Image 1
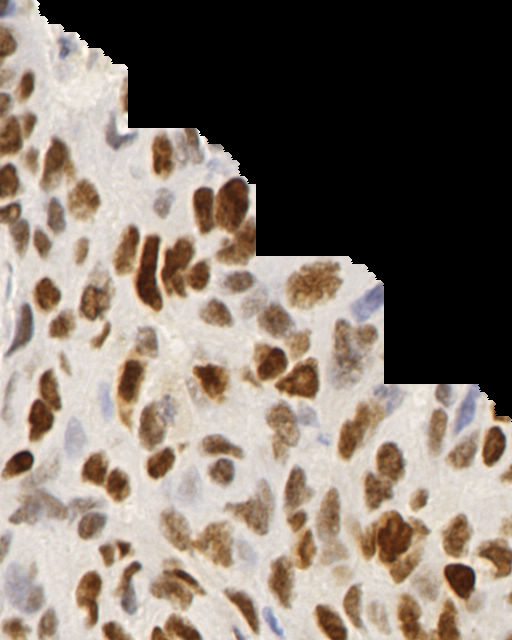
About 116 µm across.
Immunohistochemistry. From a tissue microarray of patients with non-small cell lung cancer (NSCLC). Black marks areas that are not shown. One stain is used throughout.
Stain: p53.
This field shows tumor cells.
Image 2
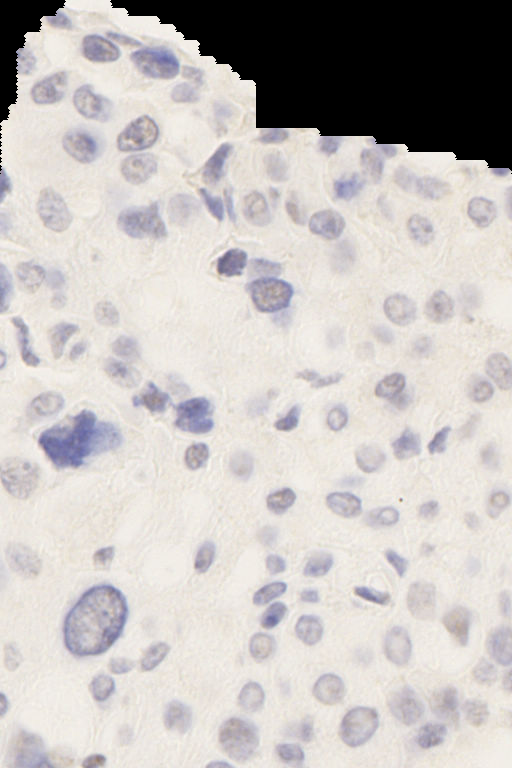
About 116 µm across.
Tumor cells.